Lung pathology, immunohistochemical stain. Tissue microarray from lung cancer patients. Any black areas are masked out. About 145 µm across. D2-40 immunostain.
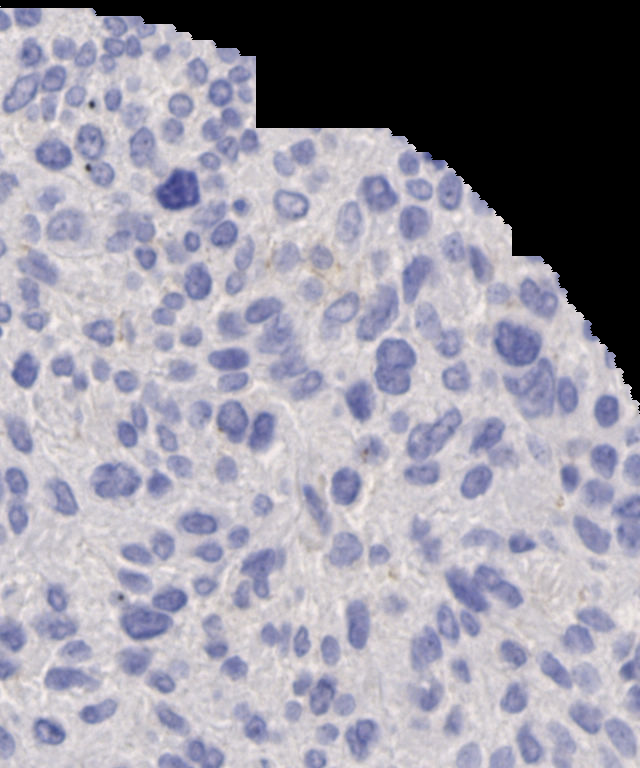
Tissue: tumor